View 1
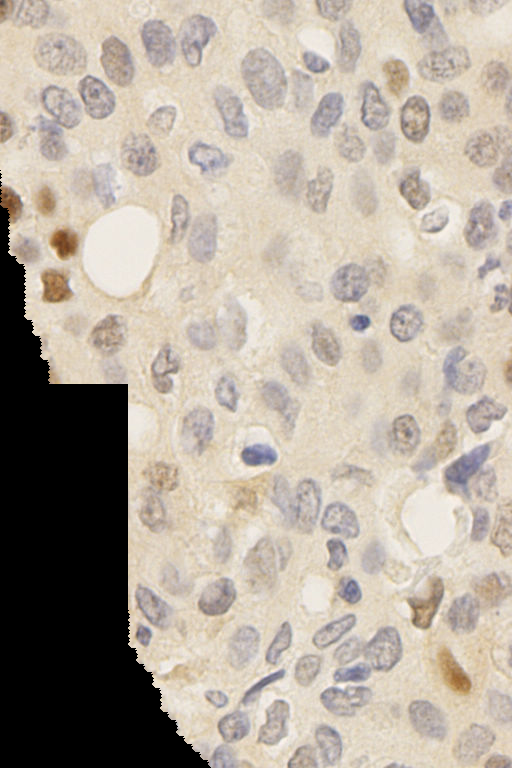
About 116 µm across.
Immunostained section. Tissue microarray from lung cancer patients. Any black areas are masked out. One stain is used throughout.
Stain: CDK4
Tissue: tumor
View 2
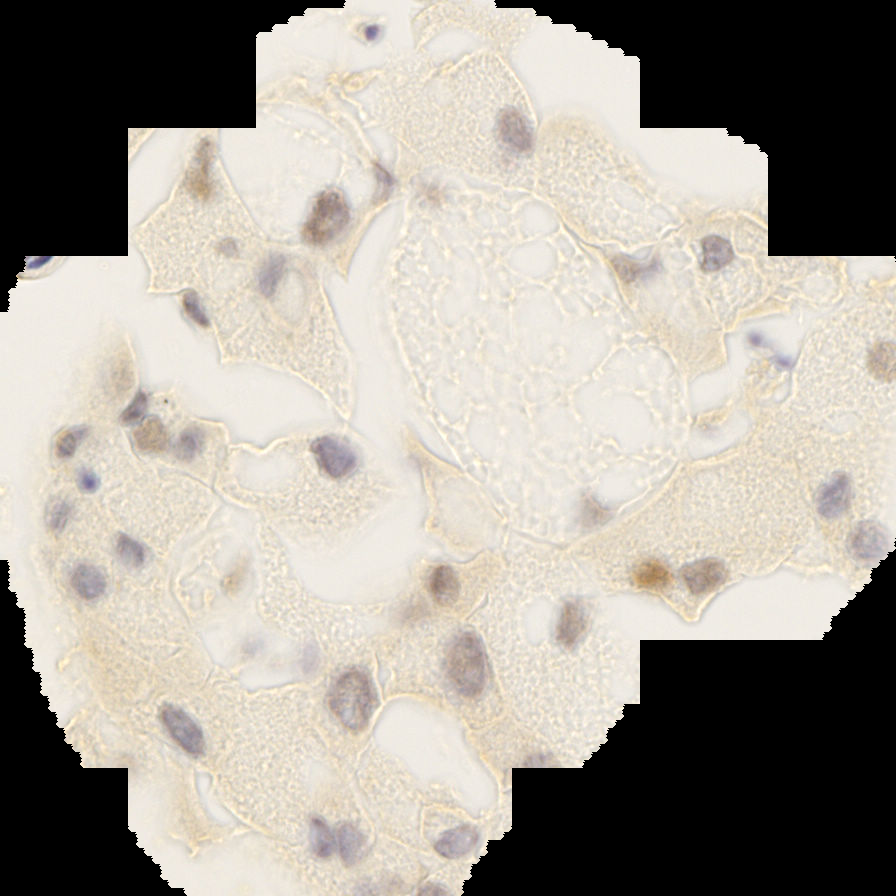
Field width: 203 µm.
Tissue: tumor